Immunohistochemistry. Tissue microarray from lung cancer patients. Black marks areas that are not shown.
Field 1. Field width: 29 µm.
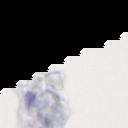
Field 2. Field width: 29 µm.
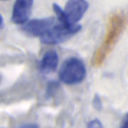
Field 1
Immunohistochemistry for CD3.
The field consists mainly of alveoli.
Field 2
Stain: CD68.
Alveoli.